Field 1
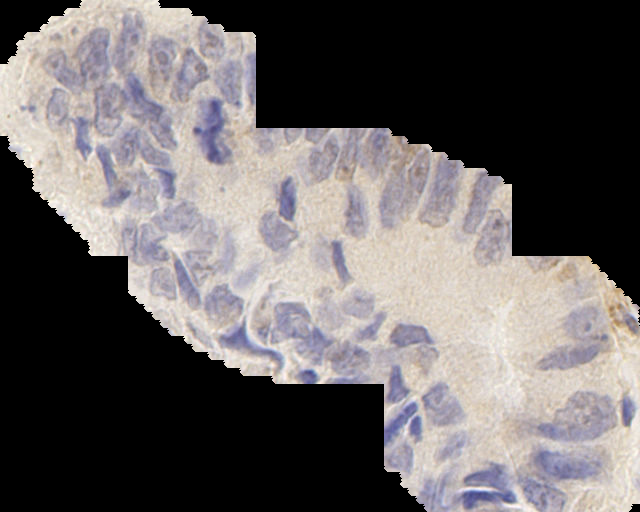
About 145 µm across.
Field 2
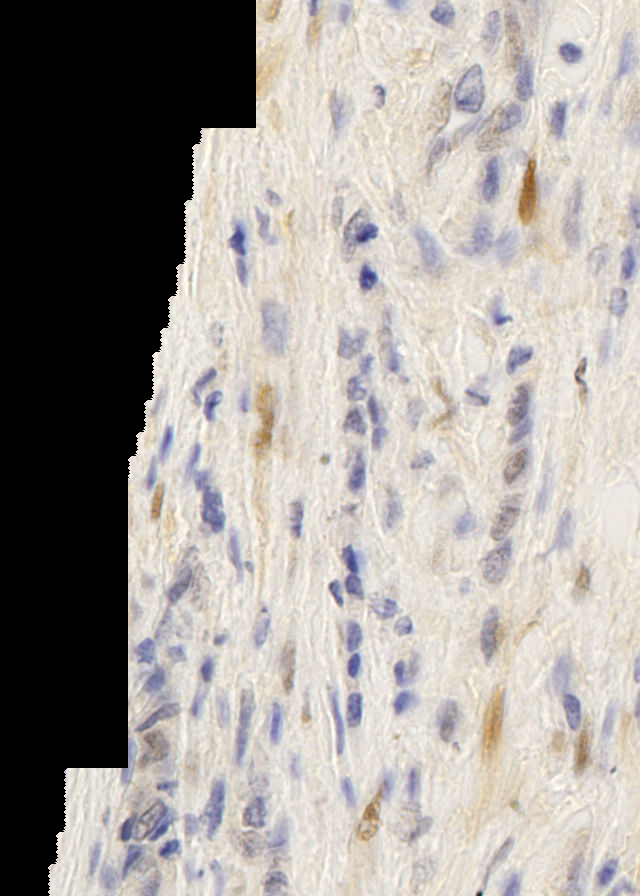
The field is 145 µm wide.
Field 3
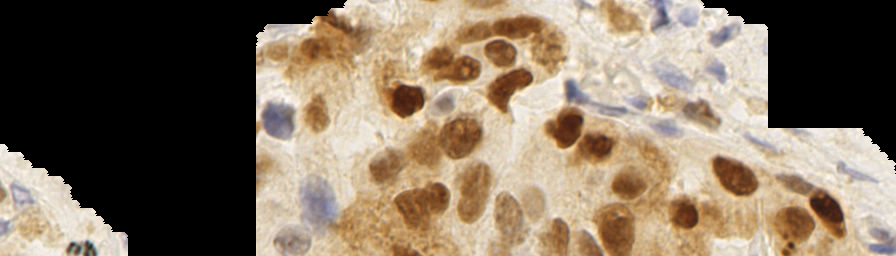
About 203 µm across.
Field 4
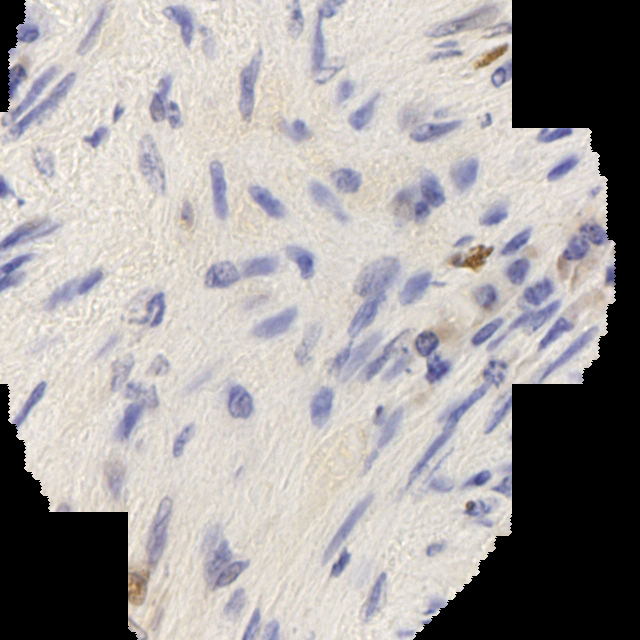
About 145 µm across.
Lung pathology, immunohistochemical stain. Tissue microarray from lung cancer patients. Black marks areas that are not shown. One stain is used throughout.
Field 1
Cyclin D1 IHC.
Predominantly tumor cells.
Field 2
Tissue type: stroma.
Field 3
The region was marked as tumor cells.
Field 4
Tissue type: stroma.